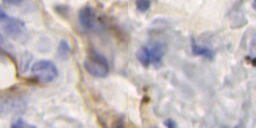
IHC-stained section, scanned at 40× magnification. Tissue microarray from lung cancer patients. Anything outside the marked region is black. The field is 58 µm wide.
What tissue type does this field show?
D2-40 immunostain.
Alveoli.